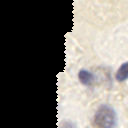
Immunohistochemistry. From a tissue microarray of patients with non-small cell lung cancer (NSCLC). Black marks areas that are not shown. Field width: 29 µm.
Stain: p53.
Predominantly alveoli.